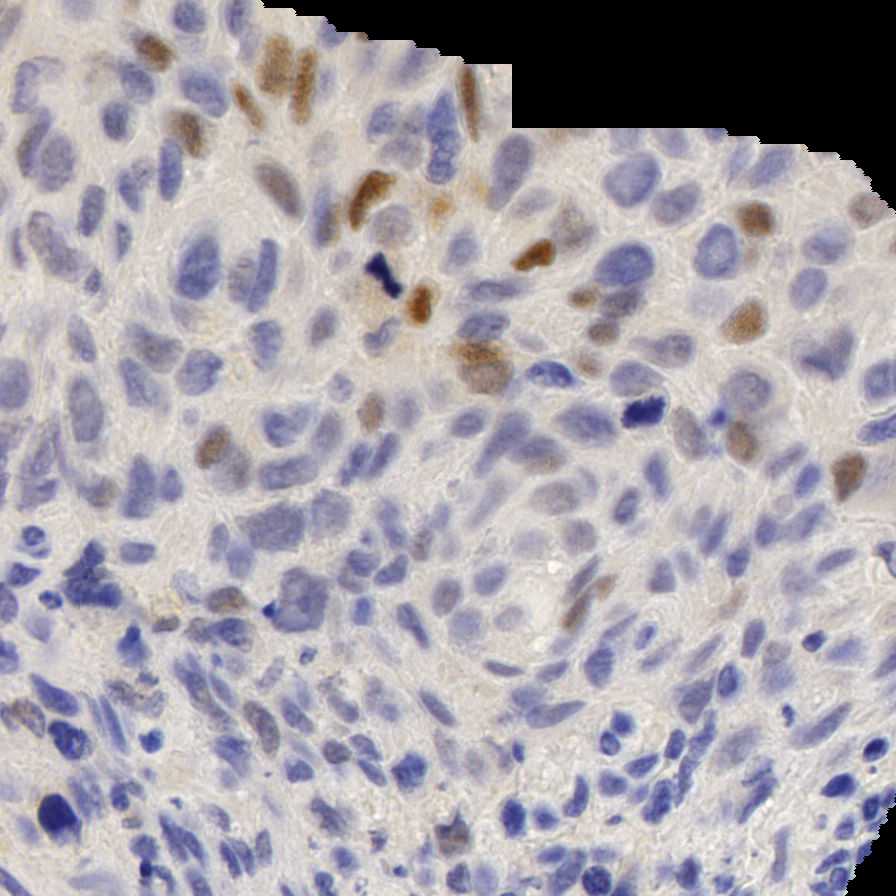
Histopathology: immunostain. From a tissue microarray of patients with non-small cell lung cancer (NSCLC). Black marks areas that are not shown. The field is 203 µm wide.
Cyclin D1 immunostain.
This field shows tumor.